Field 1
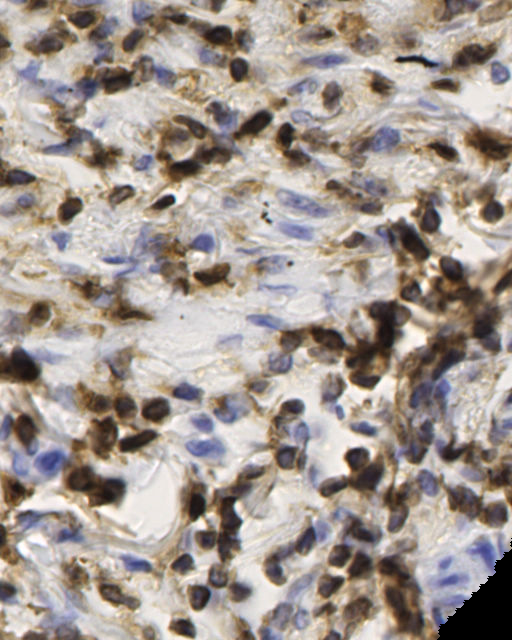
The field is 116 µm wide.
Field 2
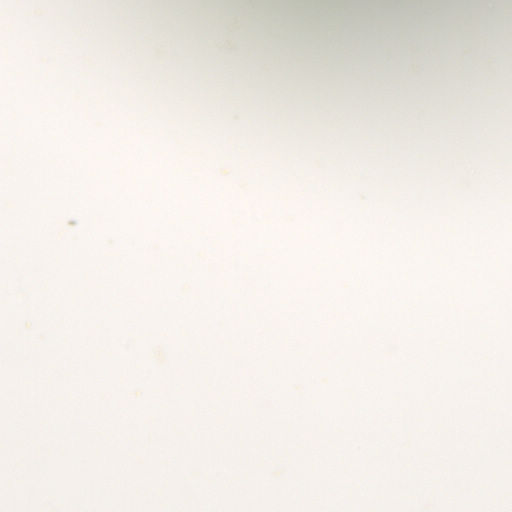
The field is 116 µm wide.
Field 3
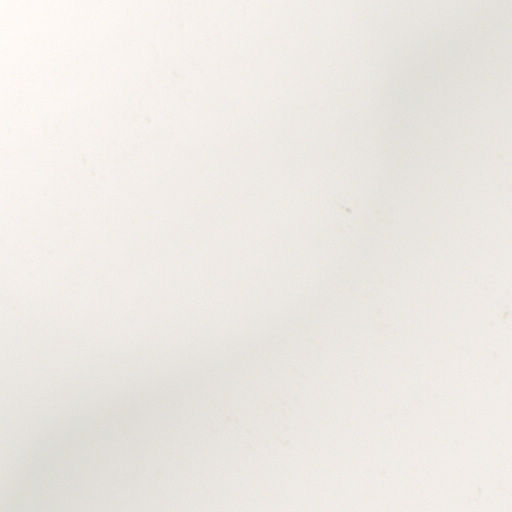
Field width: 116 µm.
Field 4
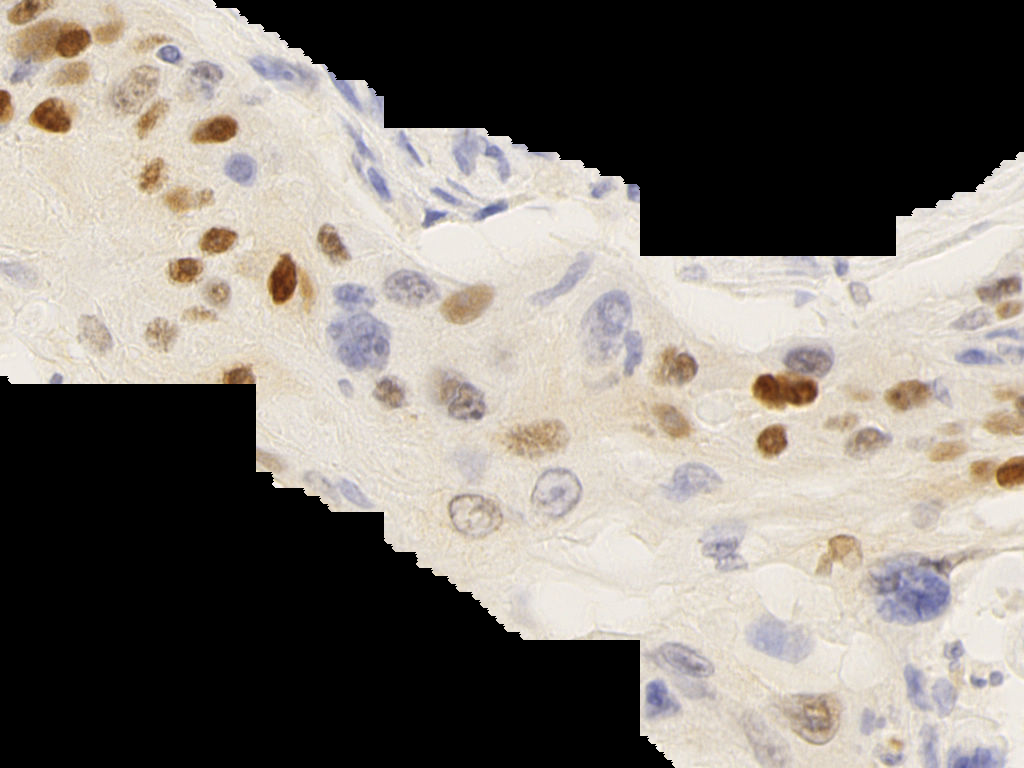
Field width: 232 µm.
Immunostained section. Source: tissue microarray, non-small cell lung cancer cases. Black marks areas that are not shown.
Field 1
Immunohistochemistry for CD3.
Immune cells.
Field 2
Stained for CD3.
Background.
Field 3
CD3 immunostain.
Background.
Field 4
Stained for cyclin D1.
Tumor cells.